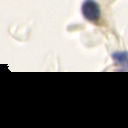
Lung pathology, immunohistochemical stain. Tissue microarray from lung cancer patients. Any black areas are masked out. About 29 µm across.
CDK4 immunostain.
Predominantly alveolar tissue.